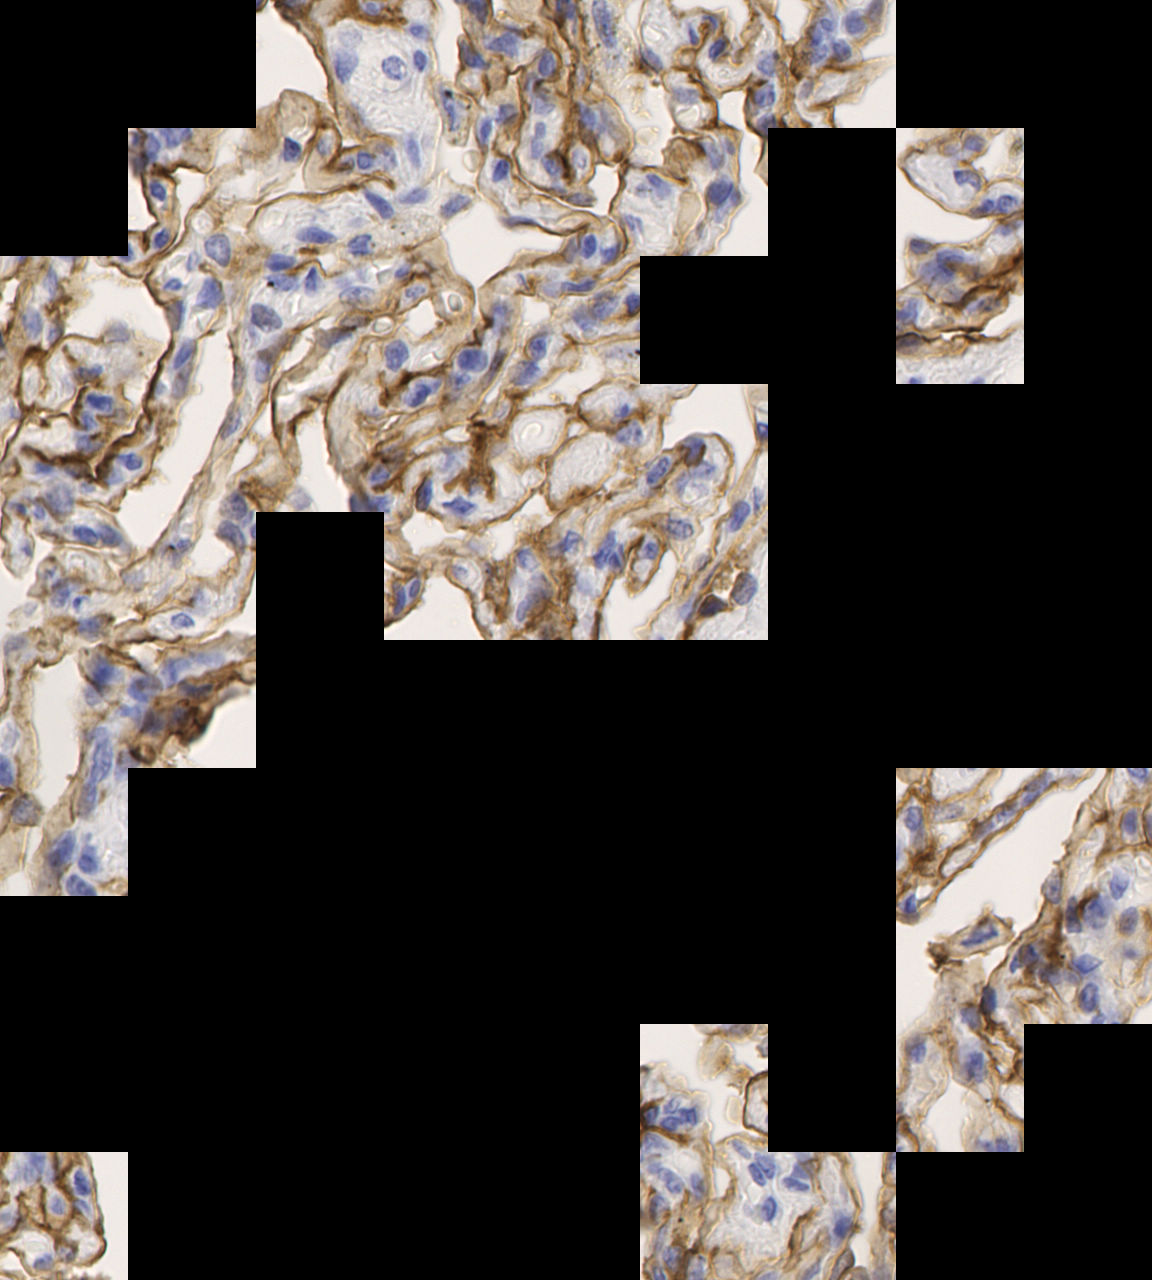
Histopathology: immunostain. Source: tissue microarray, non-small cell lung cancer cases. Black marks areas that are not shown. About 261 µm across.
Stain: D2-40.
This field shows alveoli.